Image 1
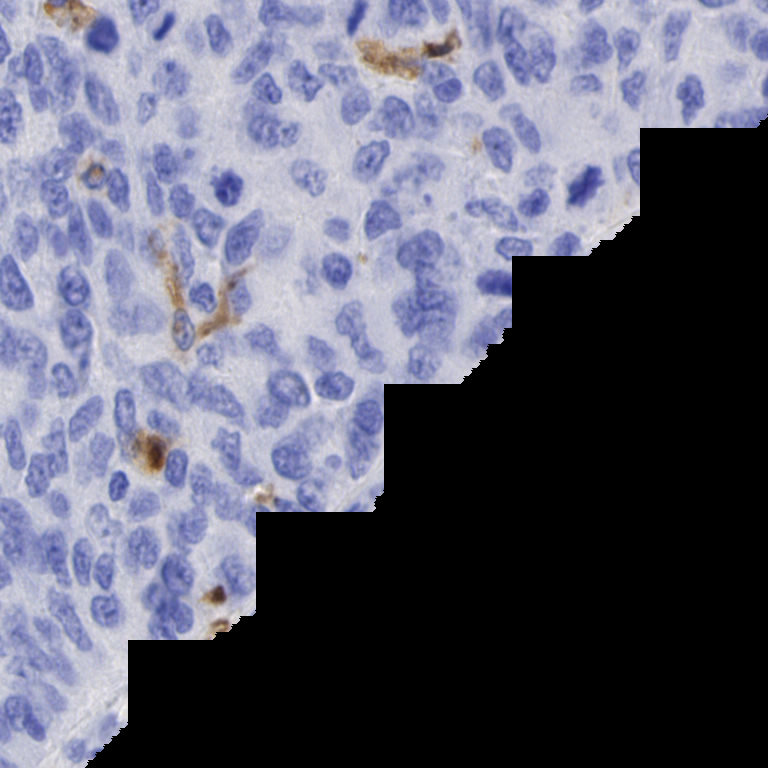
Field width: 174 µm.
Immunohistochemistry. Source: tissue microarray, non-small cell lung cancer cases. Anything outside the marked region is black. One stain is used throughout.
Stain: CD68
Tissue: tumor
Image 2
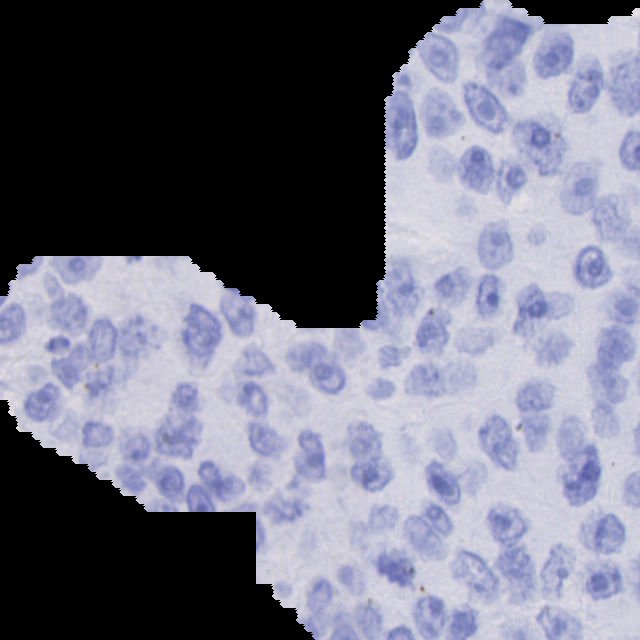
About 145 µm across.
Tissue: tumor